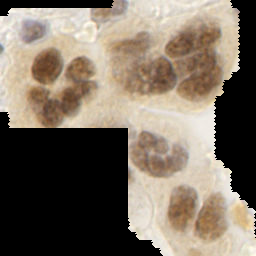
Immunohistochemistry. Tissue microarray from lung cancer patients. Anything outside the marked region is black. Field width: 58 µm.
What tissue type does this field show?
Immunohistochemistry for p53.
Tumor tissue.